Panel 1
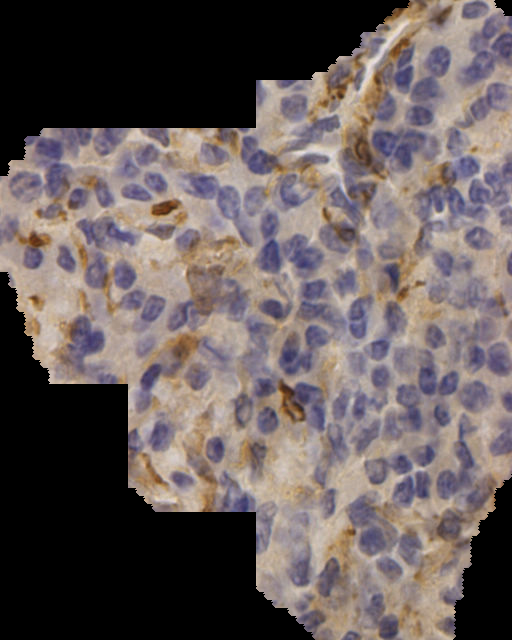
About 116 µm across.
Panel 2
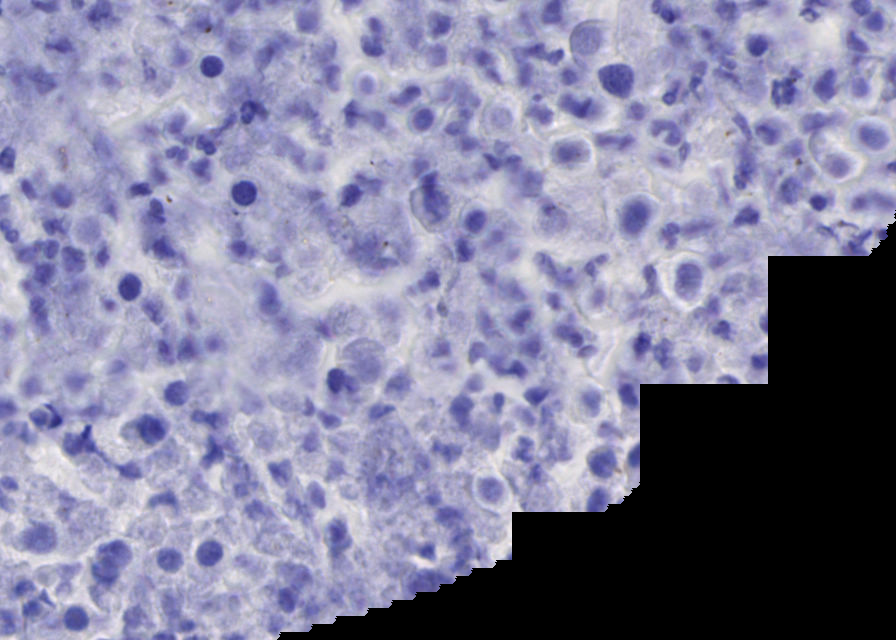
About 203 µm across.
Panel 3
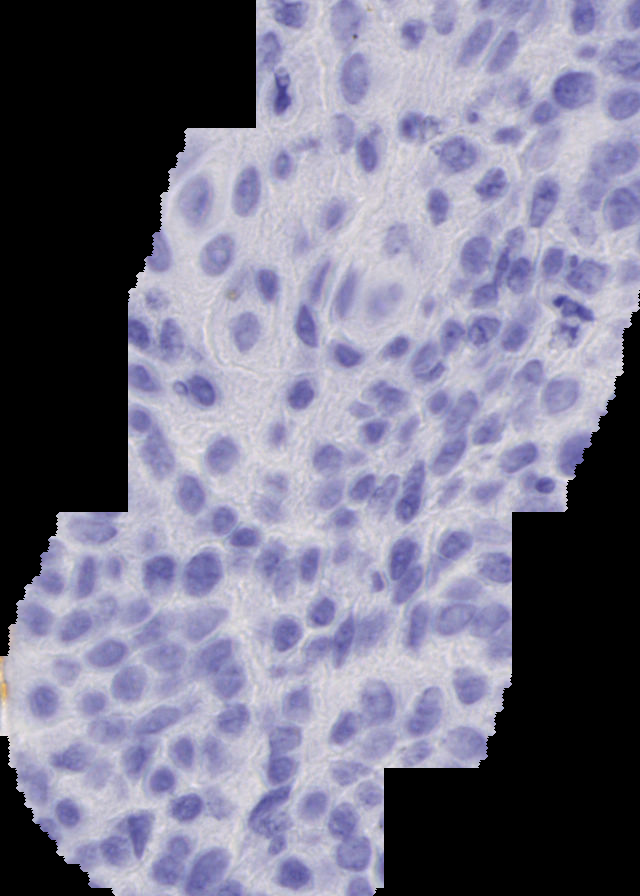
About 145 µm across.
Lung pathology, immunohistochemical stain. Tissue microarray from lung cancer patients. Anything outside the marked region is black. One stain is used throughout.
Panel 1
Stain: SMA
Tissue: immune cells
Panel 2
Tissue: tumor
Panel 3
Tissue: tumor